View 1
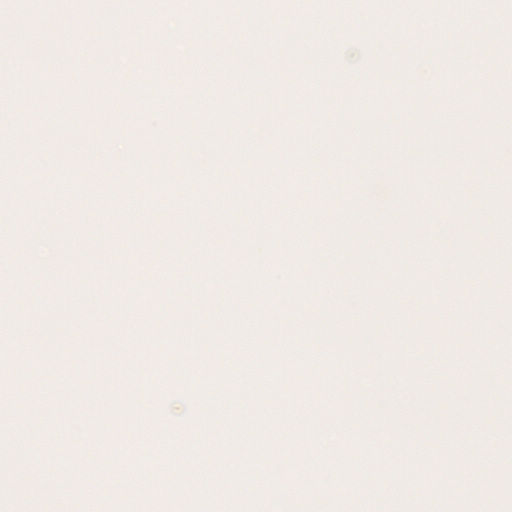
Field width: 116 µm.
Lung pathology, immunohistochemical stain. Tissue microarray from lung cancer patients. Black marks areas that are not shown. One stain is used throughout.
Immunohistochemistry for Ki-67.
{"tissue": "background"}
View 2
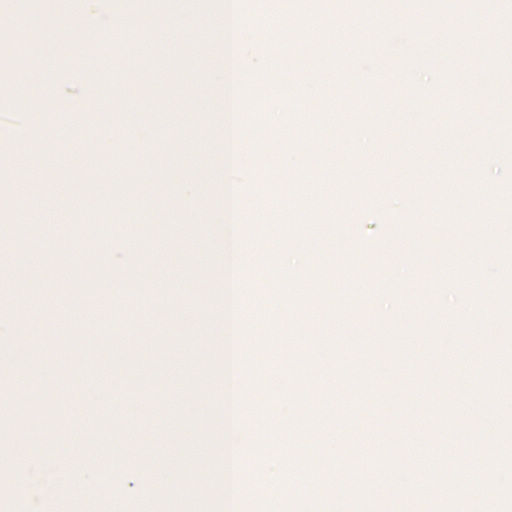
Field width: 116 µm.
{"tissue": "background"}